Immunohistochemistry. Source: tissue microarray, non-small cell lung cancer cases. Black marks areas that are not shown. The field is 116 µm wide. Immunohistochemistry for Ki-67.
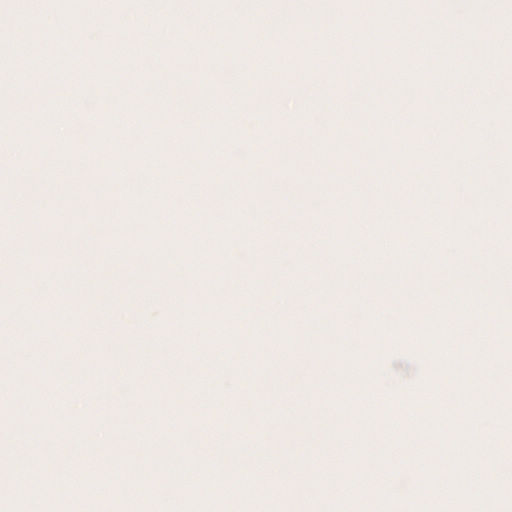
Background.